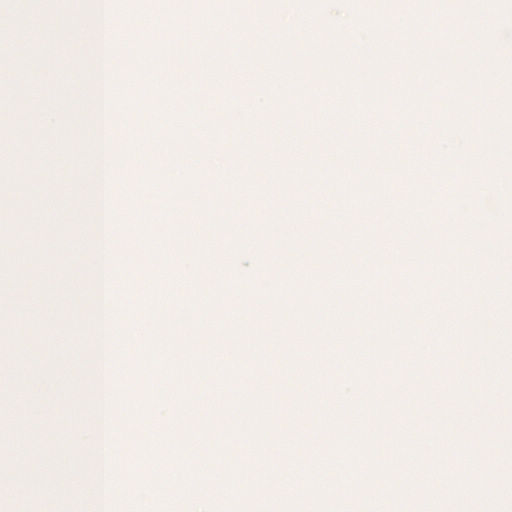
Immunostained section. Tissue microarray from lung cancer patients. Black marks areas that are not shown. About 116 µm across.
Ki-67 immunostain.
{"tissue": "background"}